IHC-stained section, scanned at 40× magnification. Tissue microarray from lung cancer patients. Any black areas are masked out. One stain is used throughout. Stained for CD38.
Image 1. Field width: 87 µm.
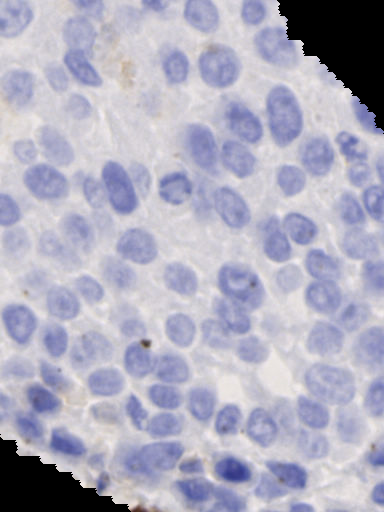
This field shows tumor cells.
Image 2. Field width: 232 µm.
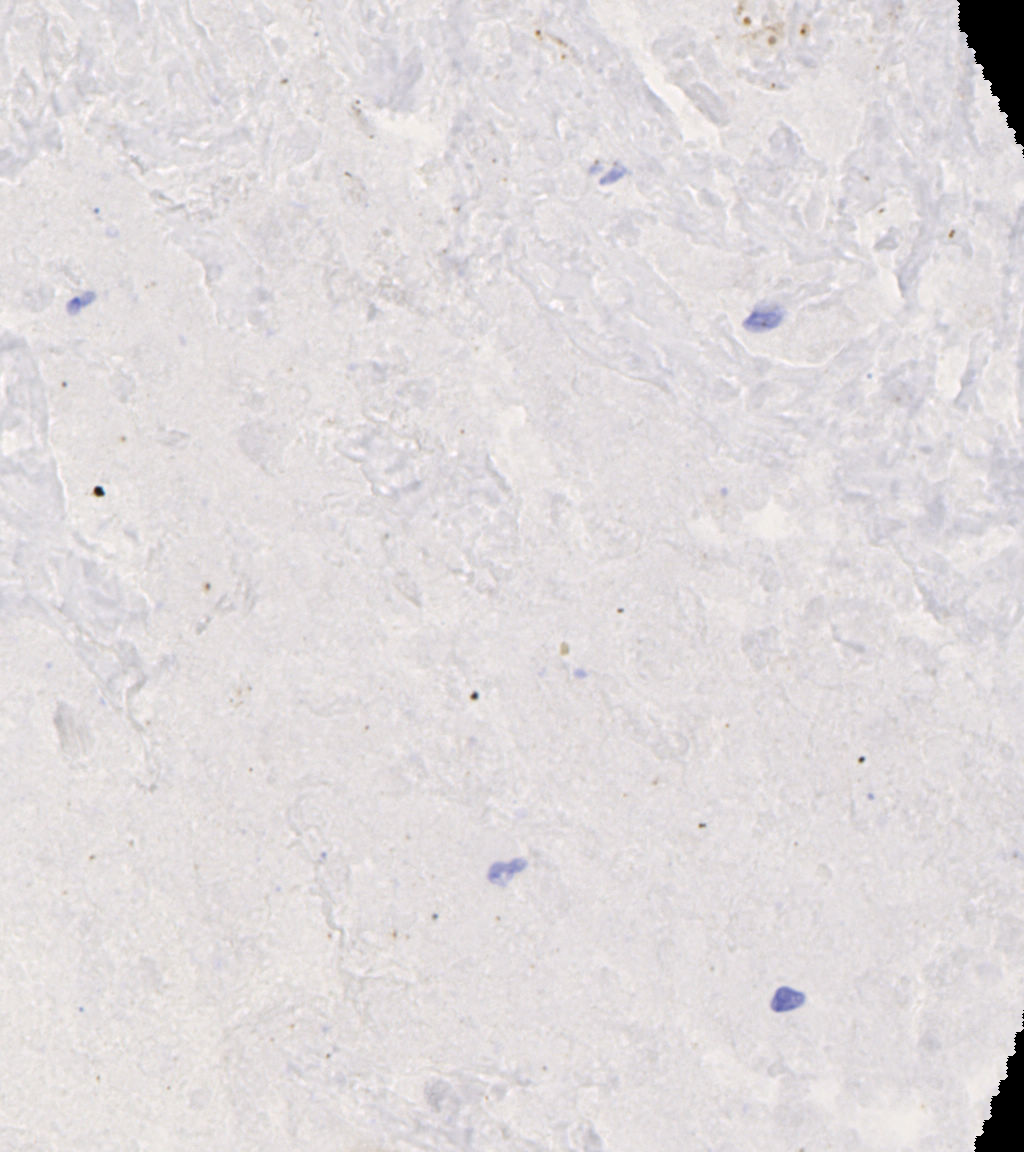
The region was marked as necrosis.
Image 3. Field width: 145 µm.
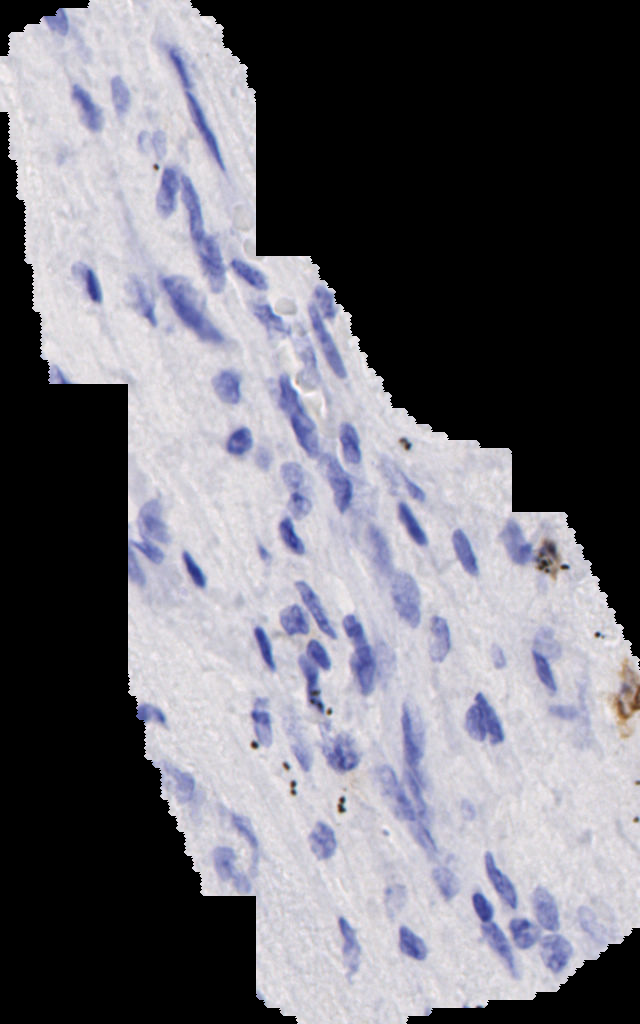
The field consists mainly of stromal tissue.
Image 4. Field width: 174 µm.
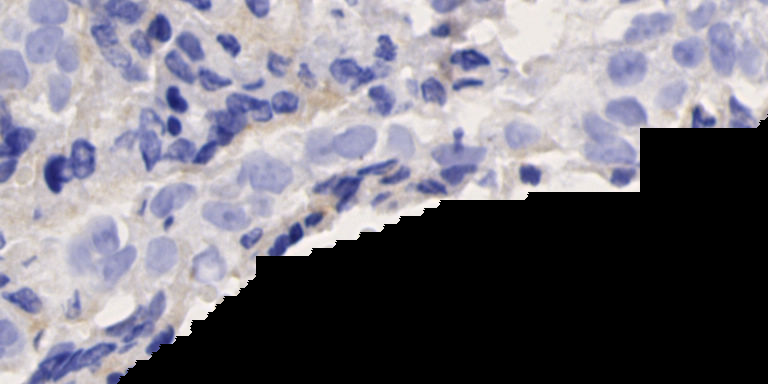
The region was marked as tumor cells.